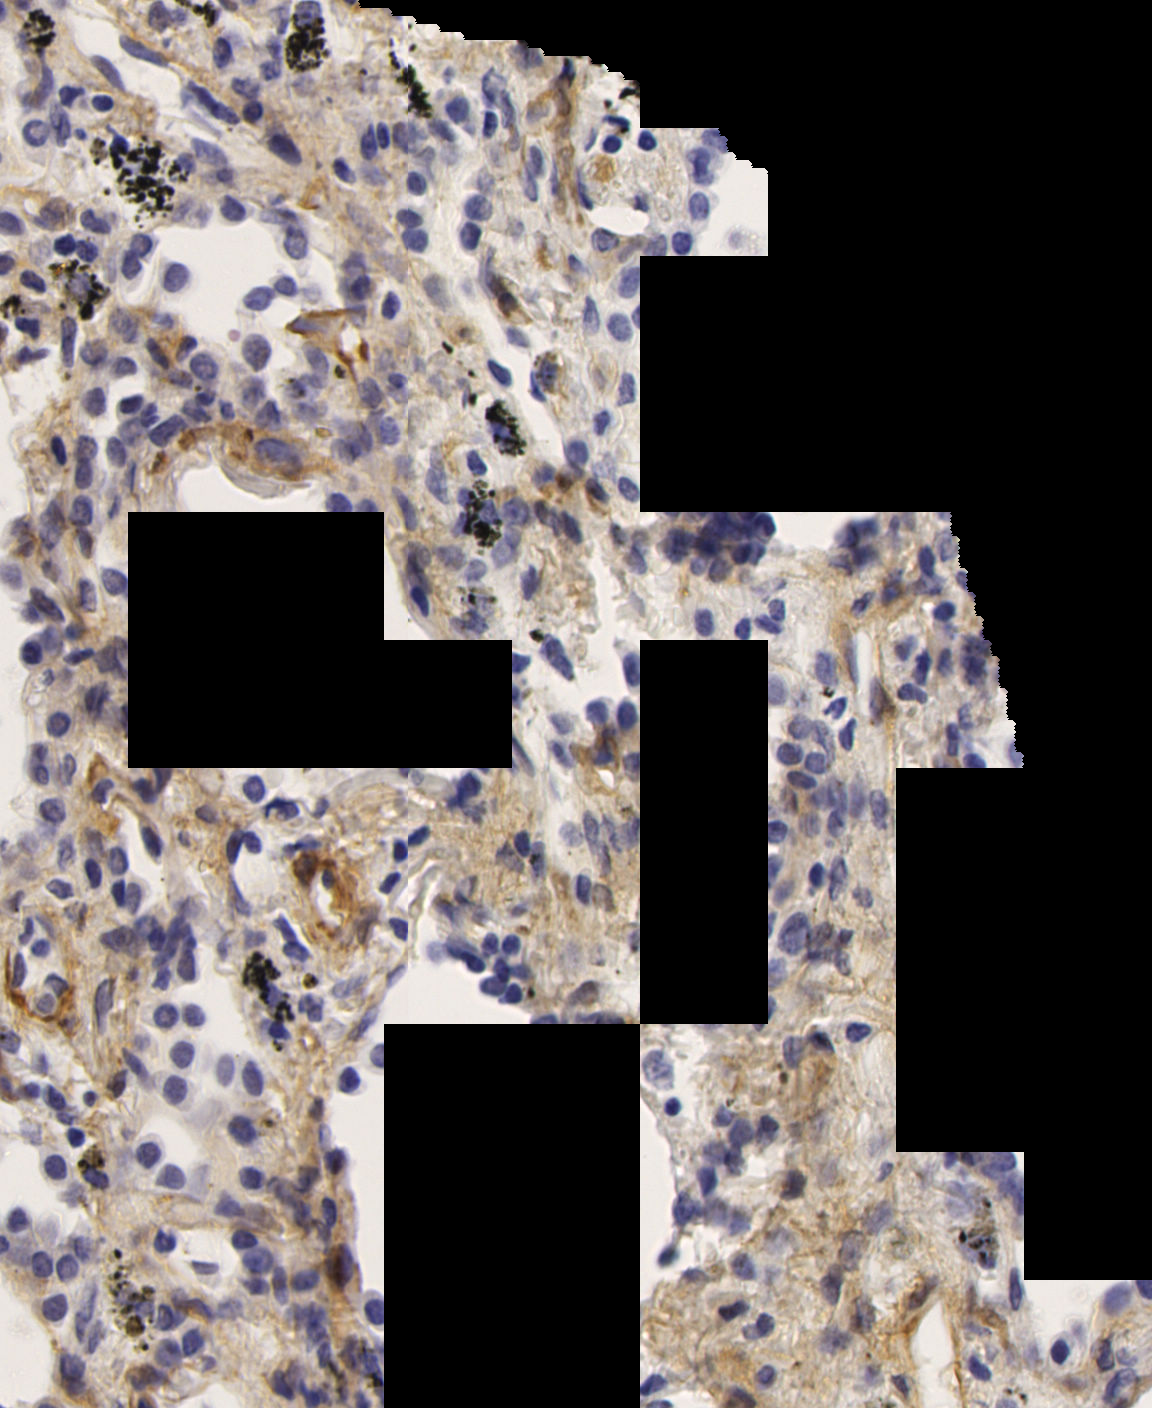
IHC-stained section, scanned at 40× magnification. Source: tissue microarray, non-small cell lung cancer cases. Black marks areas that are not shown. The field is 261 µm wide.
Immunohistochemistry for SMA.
Tissue type: alveolar tissue.